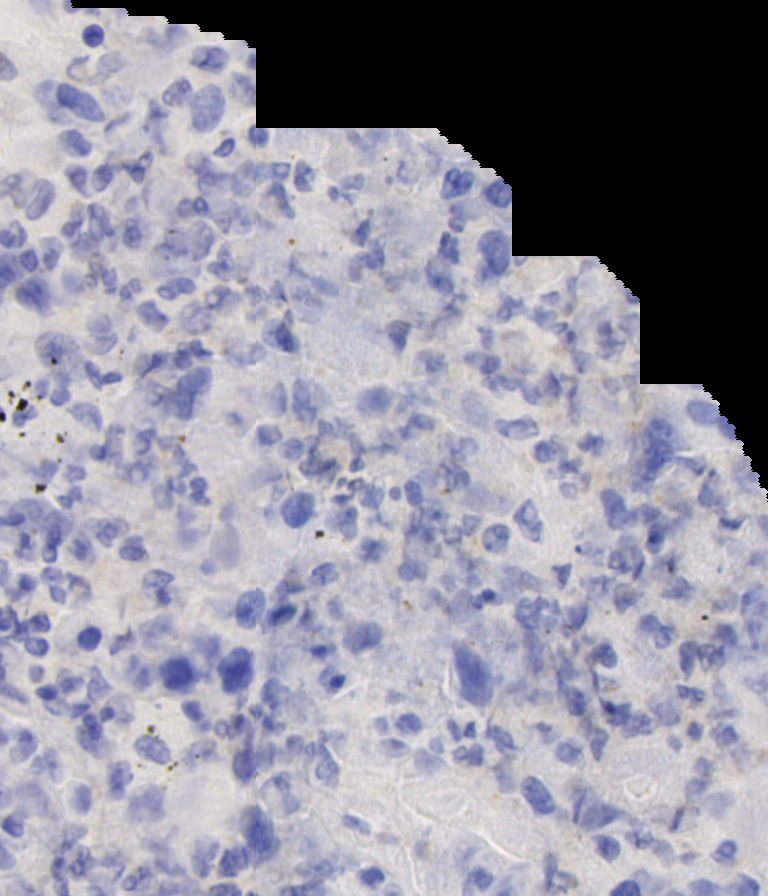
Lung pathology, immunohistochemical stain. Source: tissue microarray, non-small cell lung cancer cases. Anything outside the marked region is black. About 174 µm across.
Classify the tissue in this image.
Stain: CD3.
Tumor.